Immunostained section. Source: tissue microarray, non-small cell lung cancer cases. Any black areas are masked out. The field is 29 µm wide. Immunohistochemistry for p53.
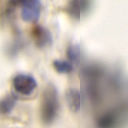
The region was marked as alveolar tissue.